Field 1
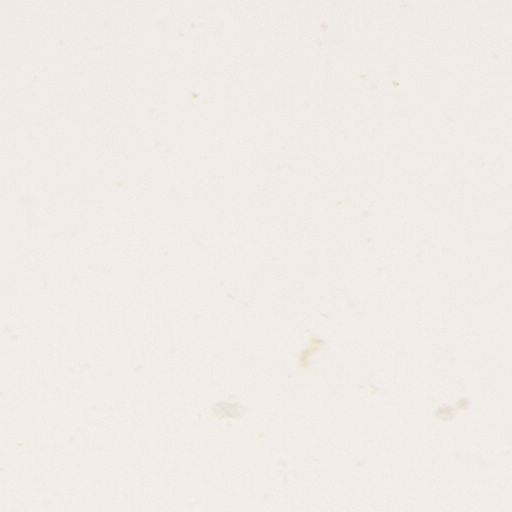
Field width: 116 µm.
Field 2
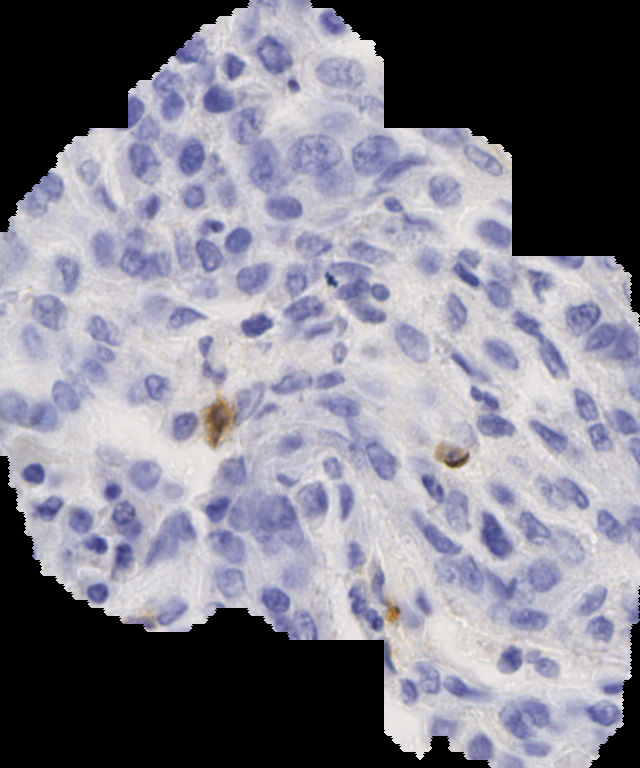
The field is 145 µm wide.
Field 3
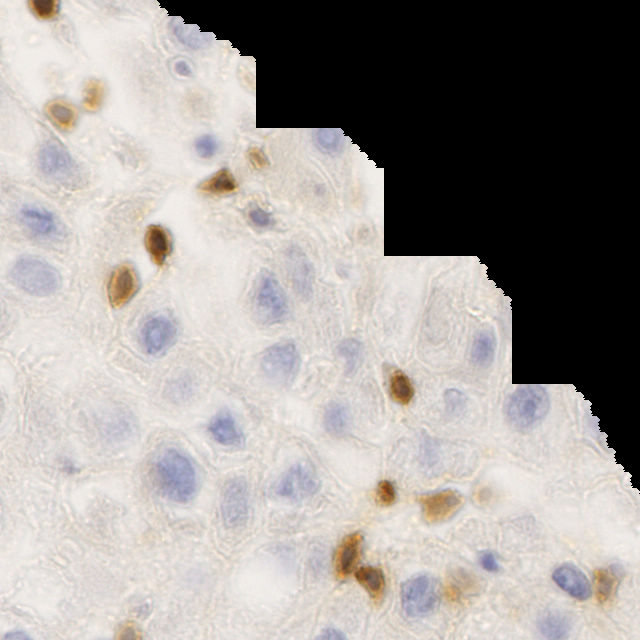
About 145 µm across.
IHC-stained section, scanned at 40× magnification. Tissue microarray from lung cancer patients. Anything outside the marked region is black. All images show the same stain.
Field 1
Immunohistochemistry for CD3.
Tissue type: background.
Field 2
This field shows tumor tissue.
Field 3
The field consists mainly of tumor tissue.